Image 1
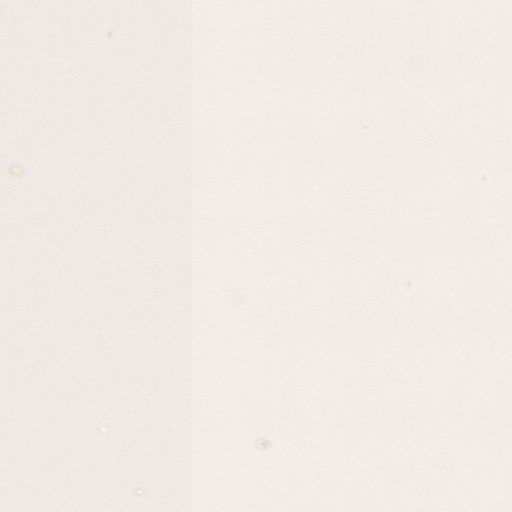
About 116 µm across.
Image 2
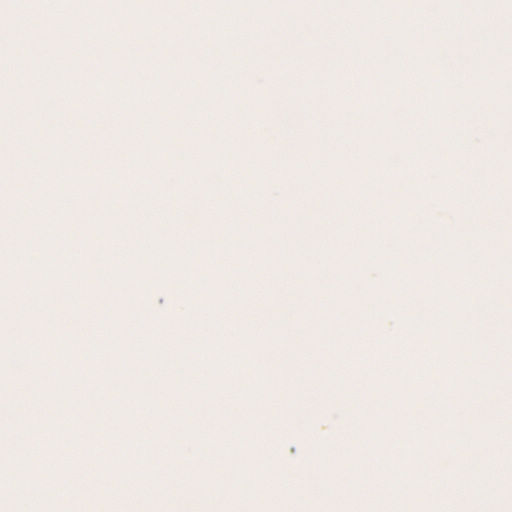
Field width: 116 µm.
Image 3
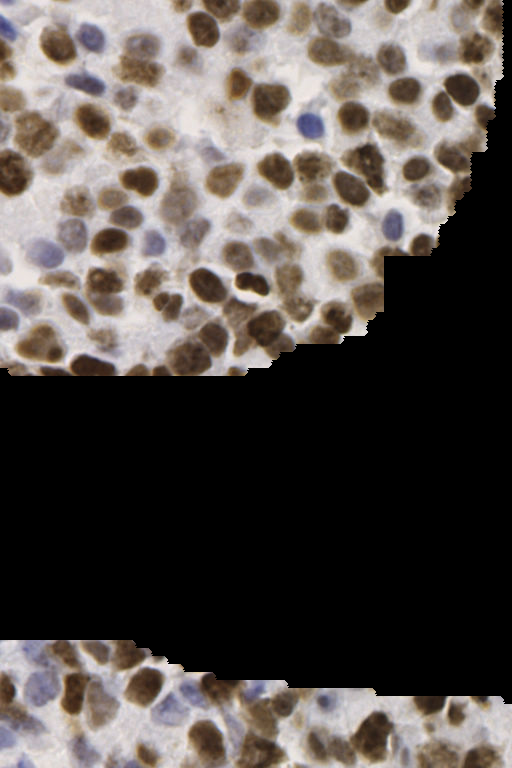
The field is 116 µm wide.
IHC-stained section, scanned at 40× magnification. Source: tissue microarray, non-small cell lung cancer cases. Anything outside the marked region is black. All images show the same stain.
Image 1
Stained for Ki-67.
Labeled "background".
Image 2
Labeled "background".
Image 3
Predominantly tumor.